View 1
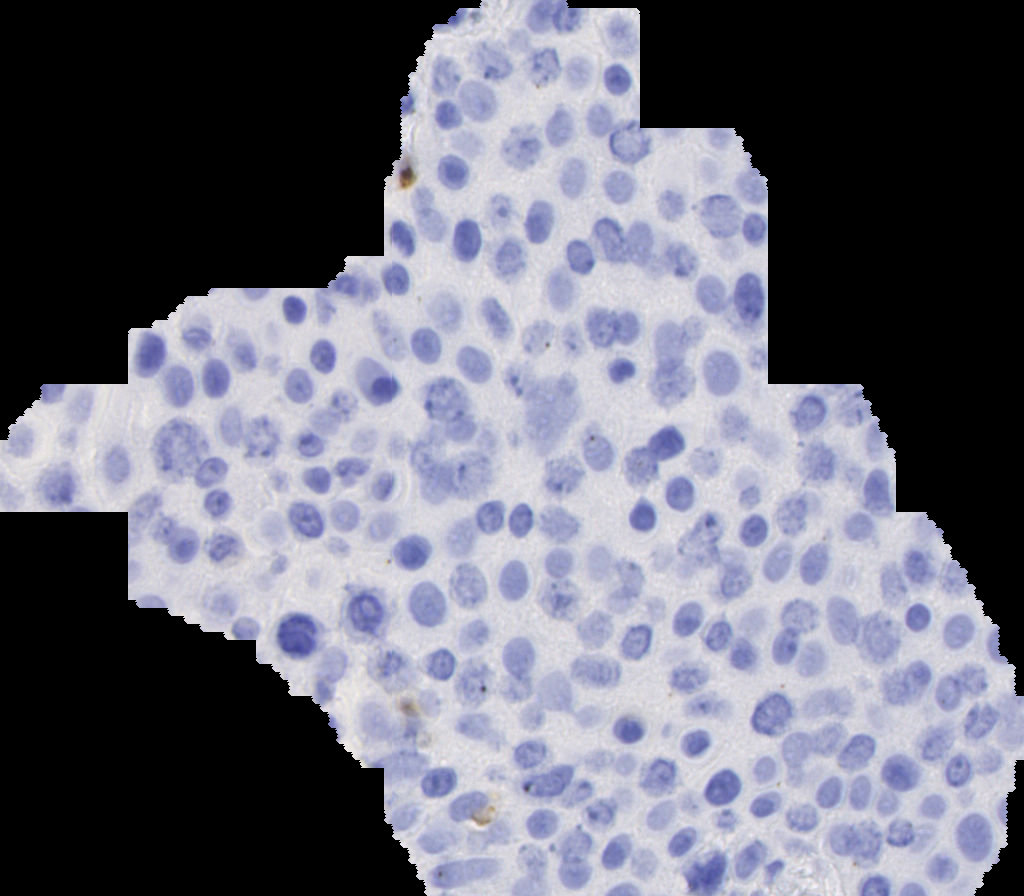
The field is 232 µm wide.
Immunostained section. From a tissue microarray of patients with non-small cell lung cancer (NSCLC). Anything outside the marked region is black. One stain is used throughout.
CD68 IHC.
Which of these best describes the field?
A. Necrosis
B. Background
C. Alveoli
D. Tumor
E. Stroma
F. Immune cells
D. Tumor
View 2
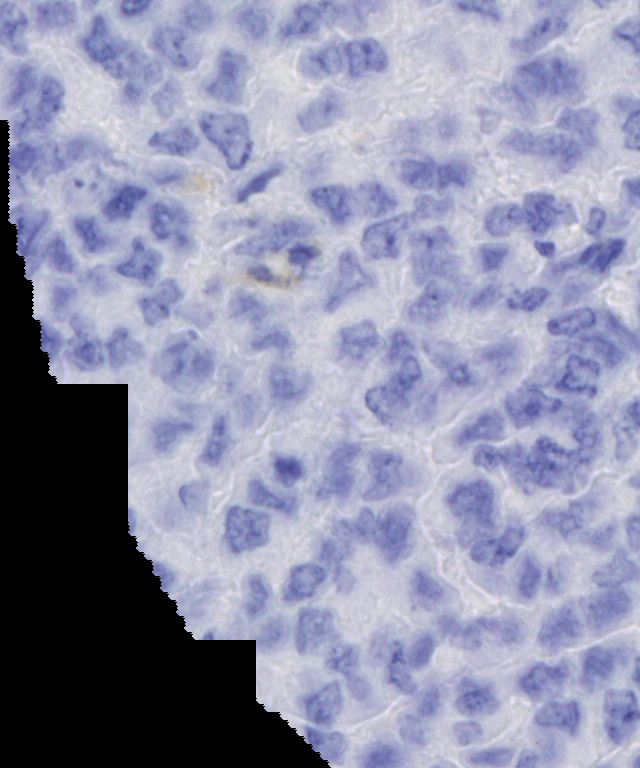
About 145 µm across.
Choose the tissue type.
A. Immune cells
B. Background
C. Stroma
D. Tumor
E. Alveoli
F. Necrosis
D. Tumor